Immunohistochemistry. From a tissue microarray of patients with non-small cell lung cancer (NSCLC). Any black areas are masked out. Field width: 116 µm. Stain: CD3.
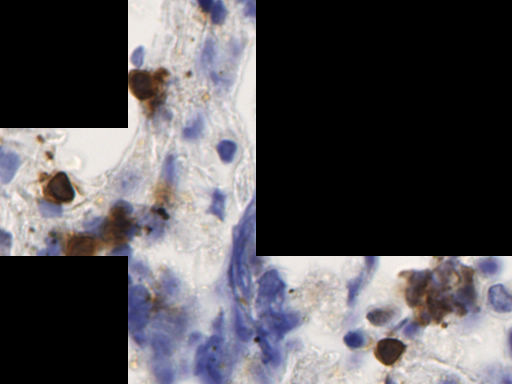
Tissue: alveoli